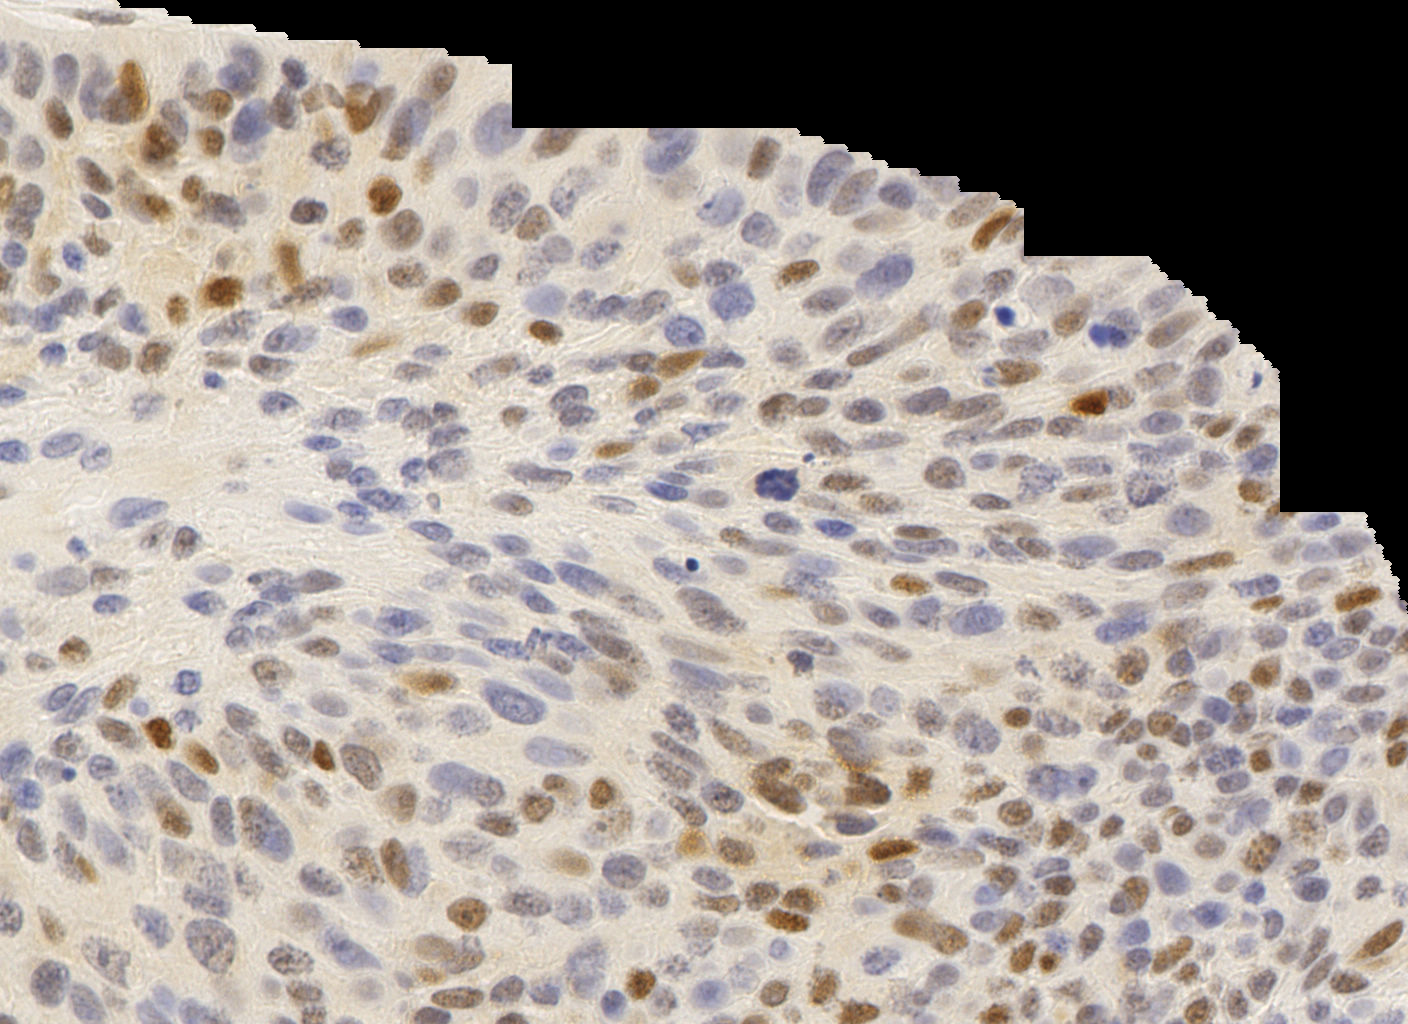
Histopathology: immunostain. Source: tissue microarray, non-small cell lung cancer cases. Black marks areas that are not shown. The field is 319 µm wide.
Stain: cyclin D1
Tissue: tumor